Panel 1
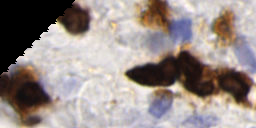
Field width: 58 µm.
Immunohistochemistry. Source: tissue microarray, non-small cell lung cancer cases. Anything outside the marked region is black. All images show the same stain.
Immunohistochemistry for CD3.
This field shows alveoli.
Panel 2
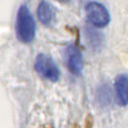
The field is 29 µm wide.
Alveoli.